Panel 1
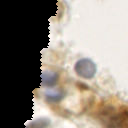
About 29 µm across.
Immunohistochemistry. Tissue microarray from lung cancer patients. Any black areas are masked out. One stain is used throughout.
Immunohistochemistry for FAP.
{"tissue": "alveoli"}
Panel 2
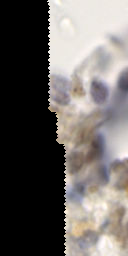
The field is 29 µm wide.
{"tissue": "alveoli"}
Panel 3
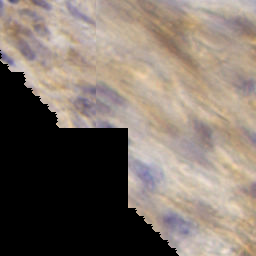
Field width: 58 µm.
{"tissue": "stroma"}
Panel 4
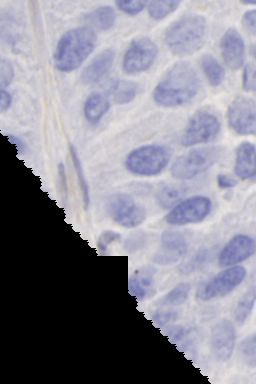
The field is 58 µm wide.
{"tissue": "tumor"}